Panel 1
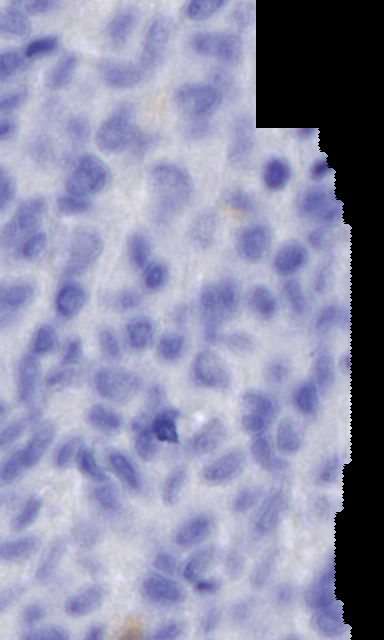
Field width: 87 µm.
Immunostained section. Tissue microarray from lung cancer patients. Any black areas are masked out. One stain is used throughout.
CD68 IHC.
The field consists mainly of tumor tissue.
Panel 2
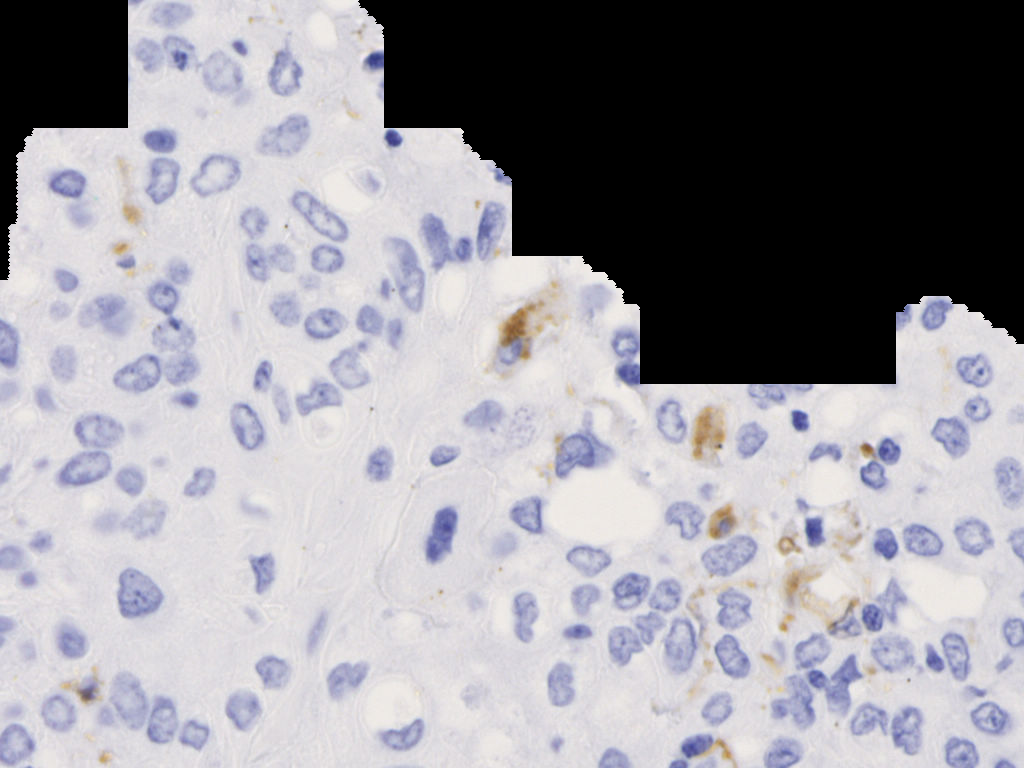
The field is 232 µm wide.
This field shows tumor tissue.